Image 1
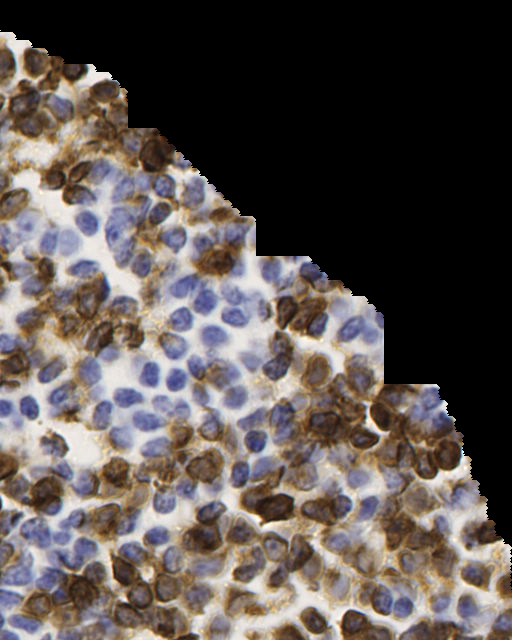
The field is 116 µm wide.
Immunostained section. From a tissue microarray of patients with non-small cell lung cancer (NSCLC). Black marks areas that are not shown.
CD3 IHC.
This field shows immune cells.
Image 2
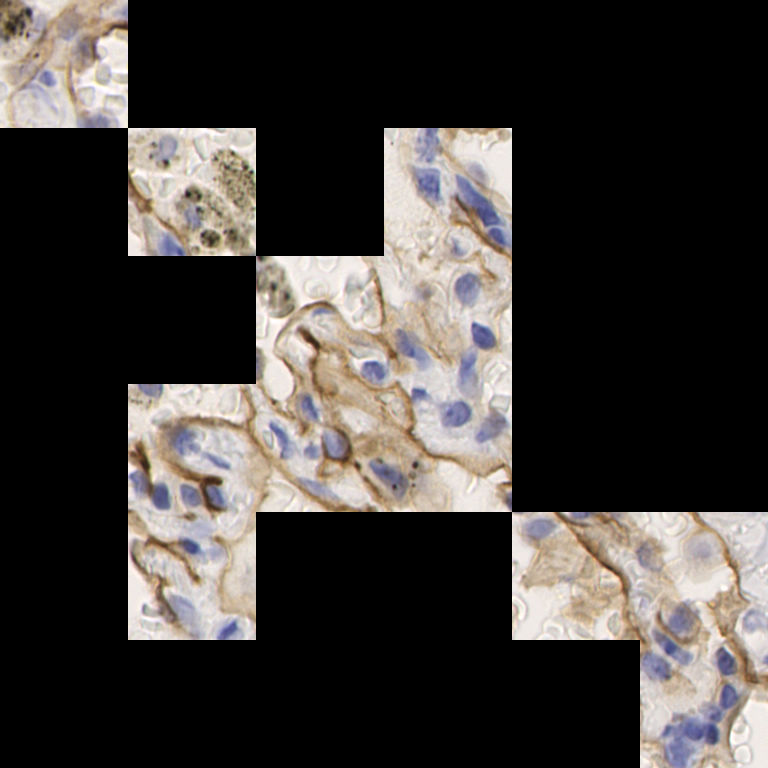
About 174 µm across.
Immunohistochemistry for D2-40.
Predominantly alveolar tissue.
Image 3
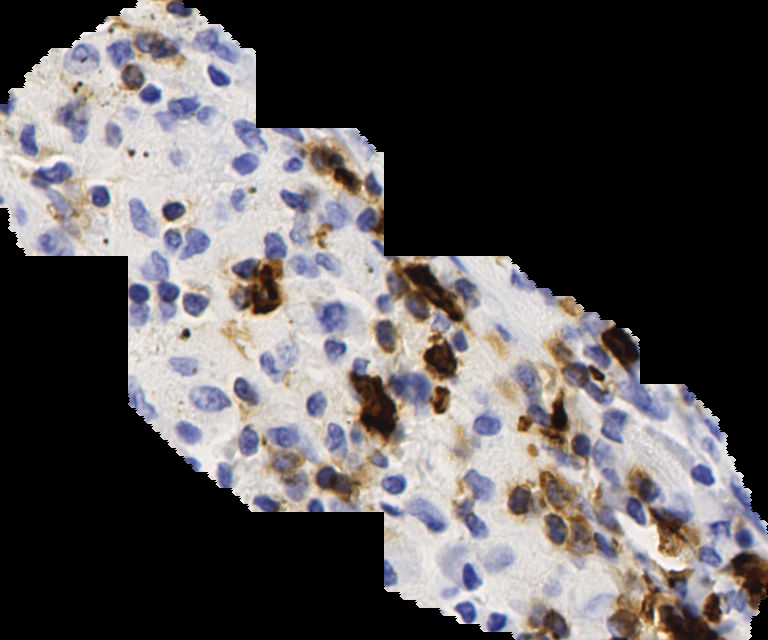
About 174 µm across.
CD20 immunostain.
The region was marked as immune cells.